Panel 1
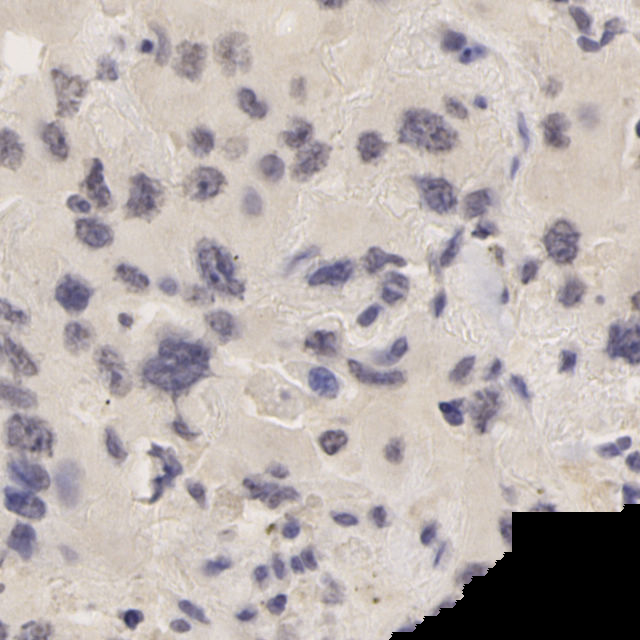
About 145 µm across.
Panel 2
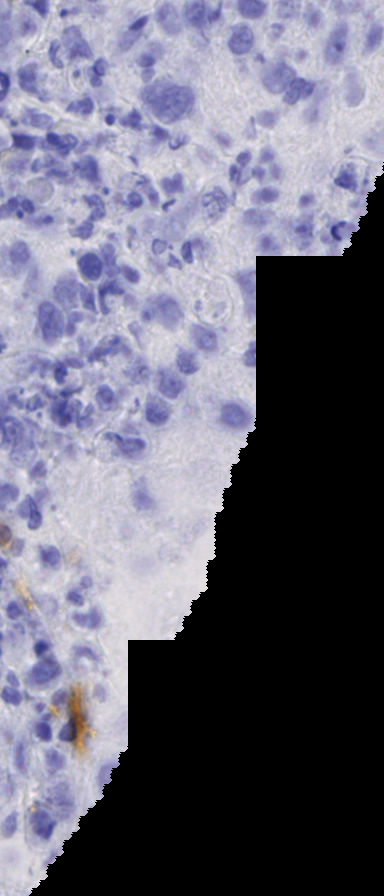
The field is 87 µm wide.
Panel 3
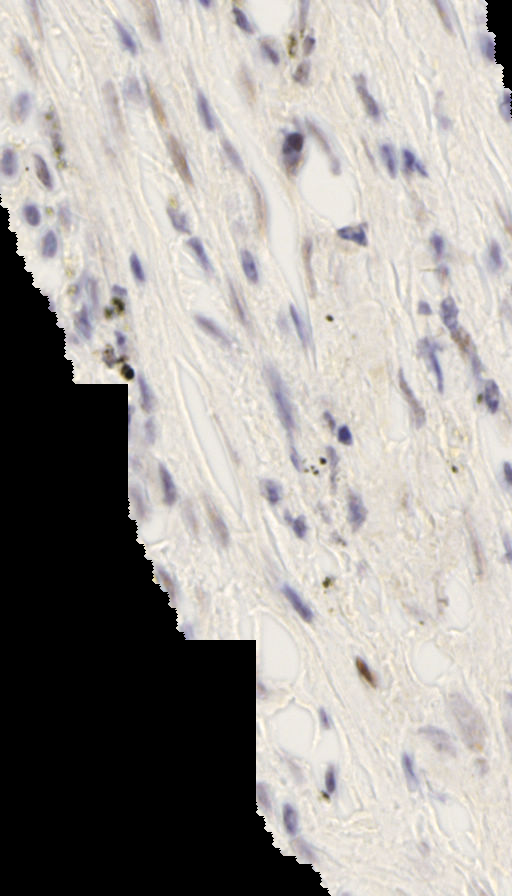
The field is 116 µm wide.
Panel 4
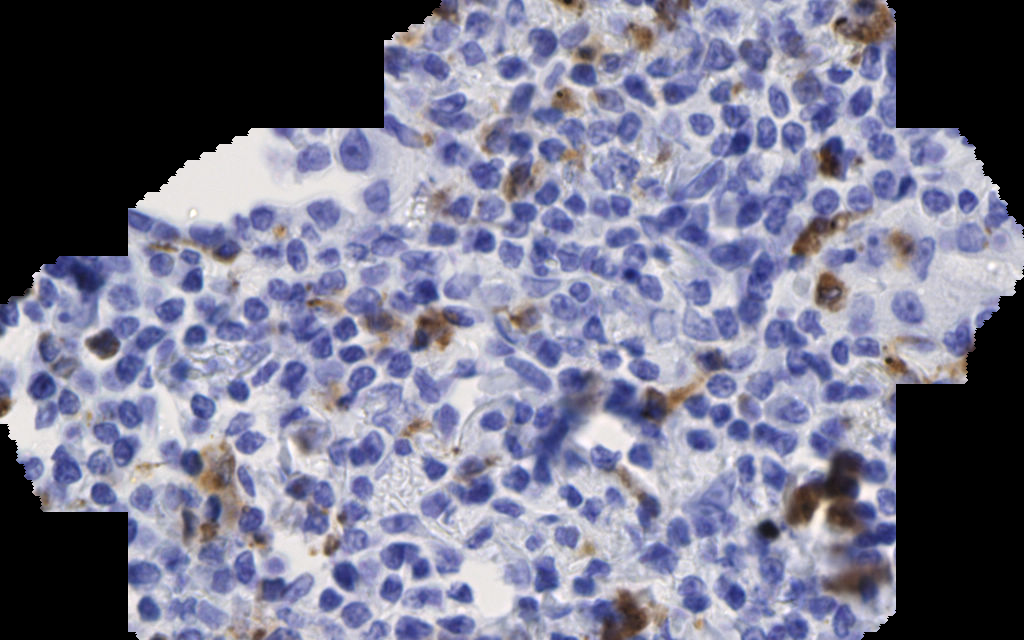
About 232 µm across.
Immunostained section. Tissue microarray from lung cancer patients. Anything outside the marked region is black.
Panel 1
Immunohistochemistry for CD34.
The region was marked as tumor.
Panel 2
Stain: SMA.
Tissue type: tumor.
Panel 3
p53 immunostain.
Predominantly stroma.
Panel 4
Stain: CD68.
This field shows immune cells.